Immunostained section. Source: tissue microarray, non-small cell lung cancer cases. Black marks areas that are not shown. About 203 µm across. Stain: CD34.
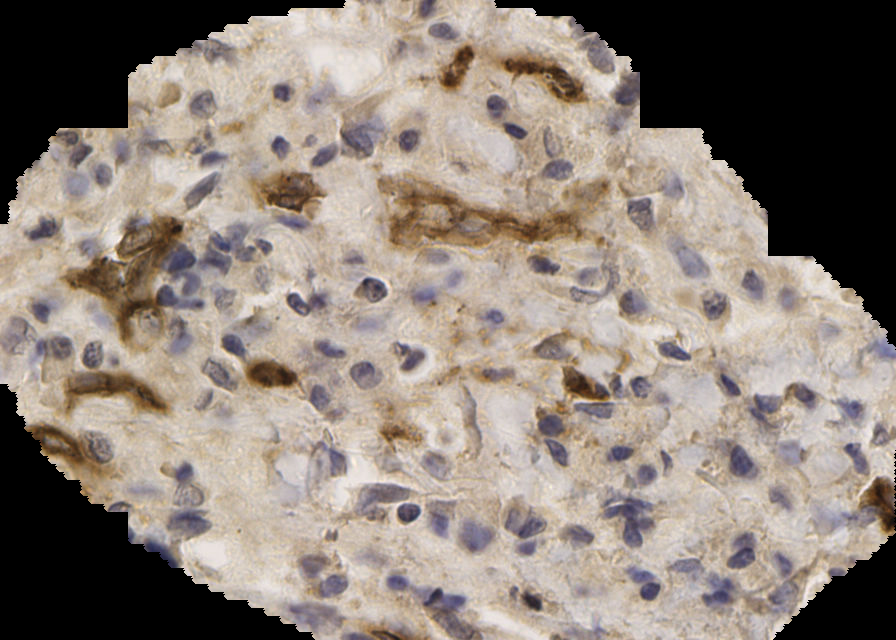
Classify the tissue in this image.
Stromal tissue.